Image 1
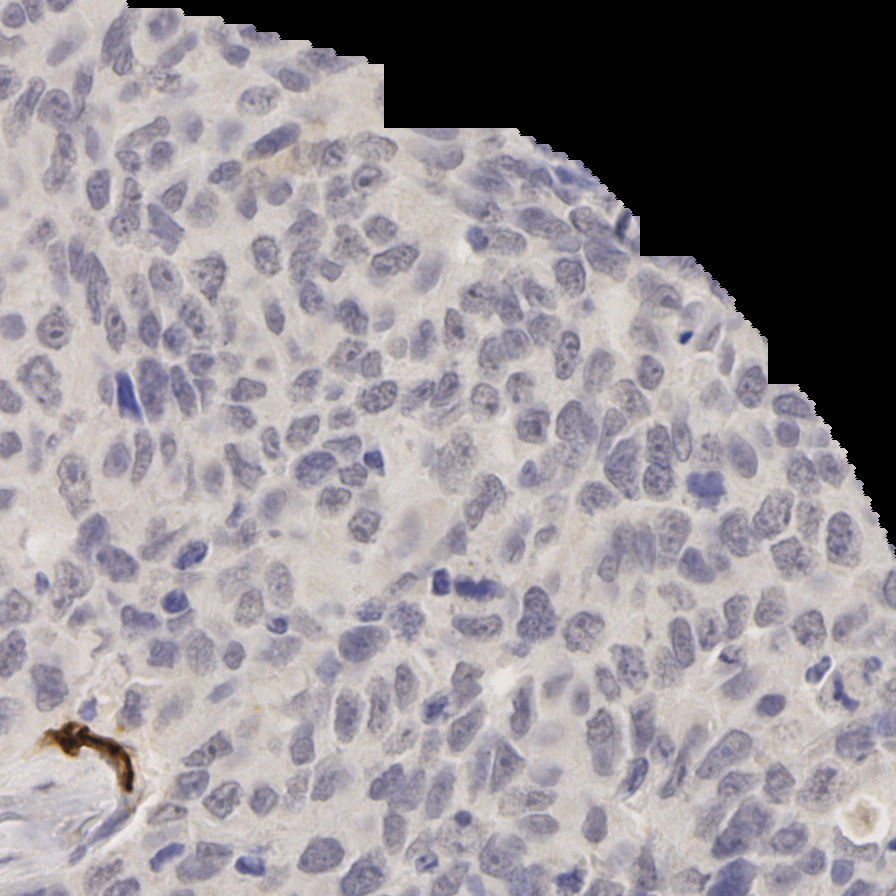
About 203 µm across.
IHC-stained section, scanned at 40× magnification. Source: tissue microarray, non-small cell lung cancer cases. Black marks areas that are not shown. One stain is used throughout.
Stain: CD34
Tissue: tumor
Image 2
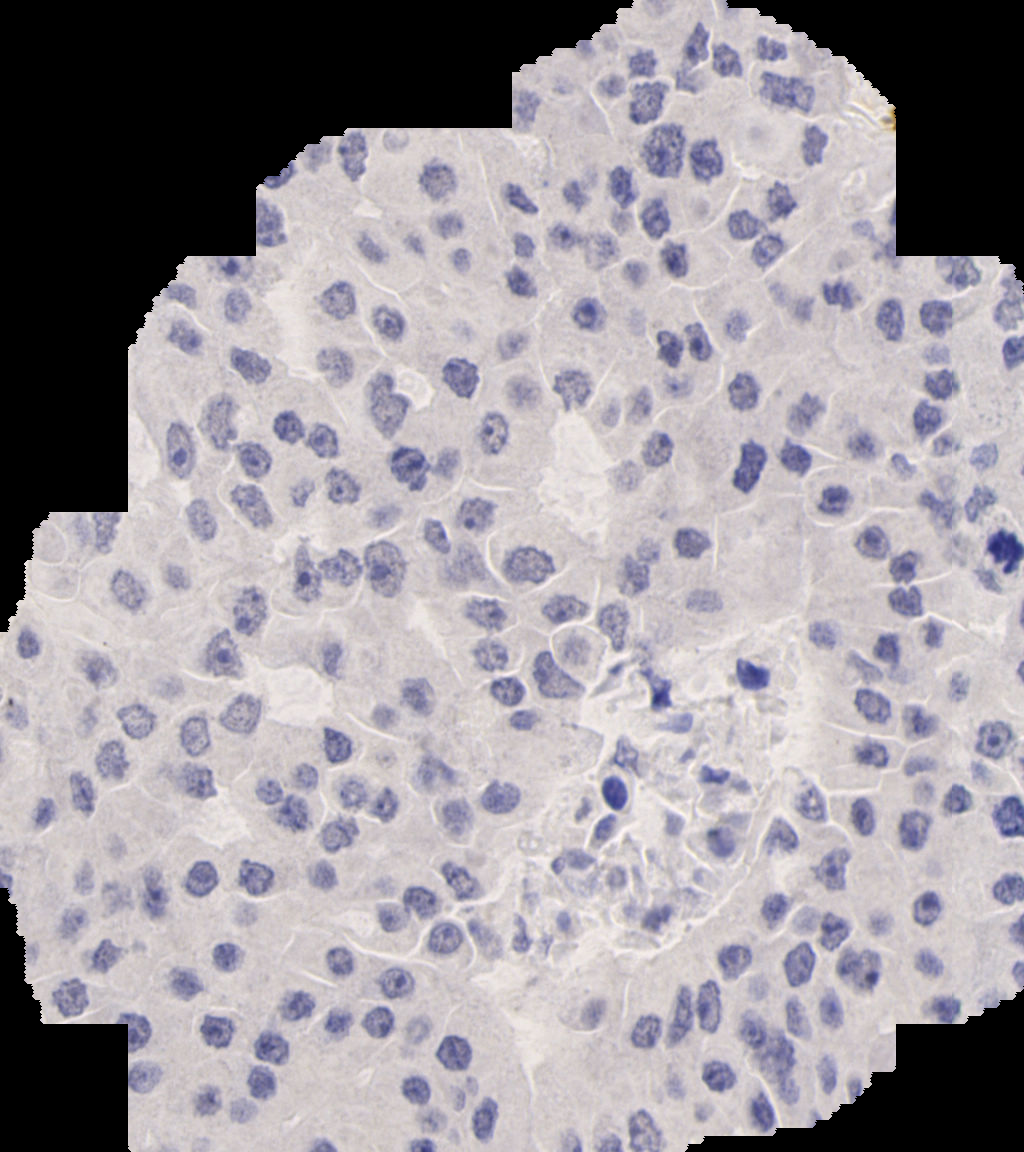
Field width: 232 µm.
Tissue: tumor
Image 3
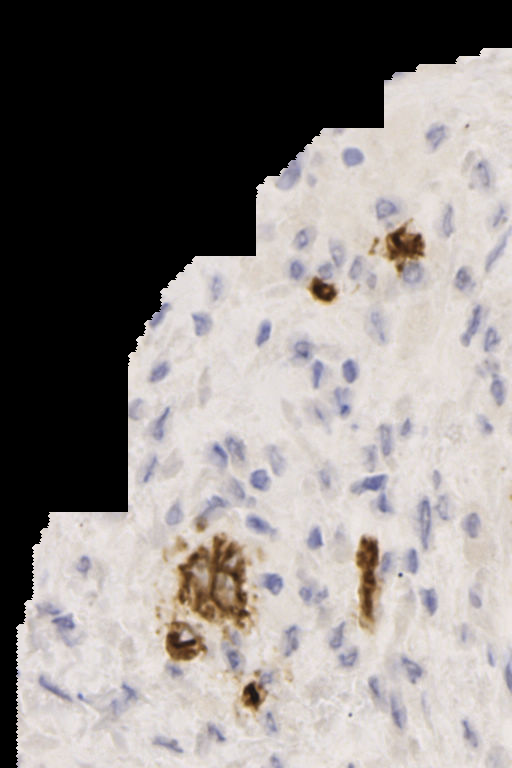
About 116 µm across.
Tissue: stroma
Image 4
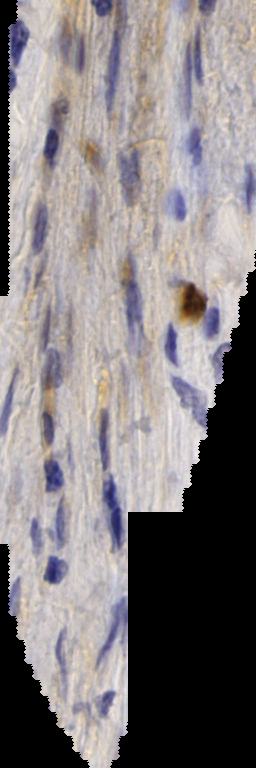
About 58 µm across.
Tissue: stroma